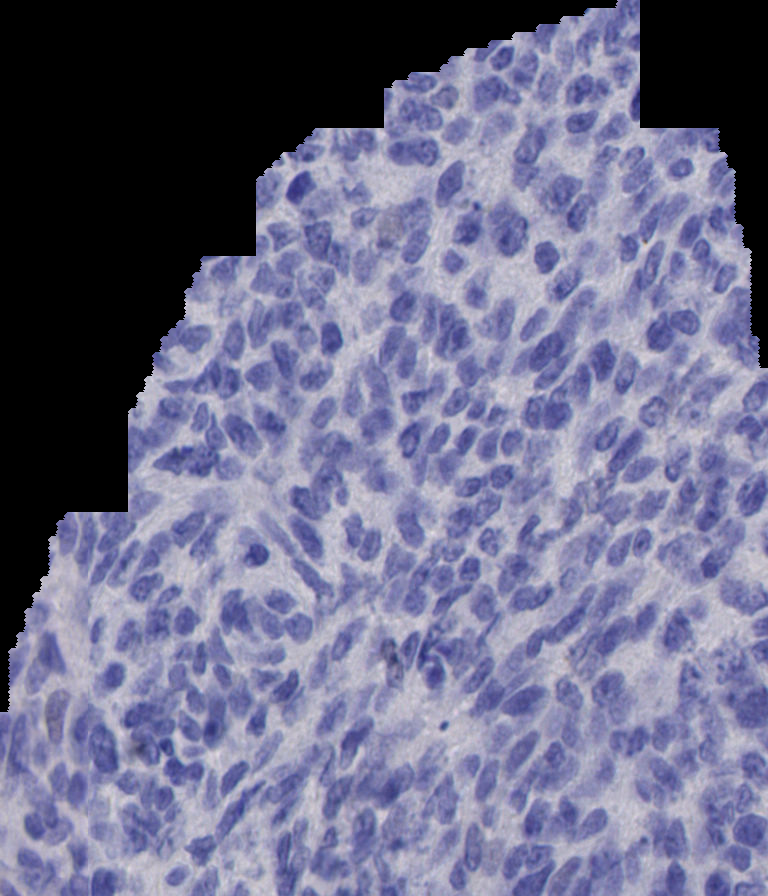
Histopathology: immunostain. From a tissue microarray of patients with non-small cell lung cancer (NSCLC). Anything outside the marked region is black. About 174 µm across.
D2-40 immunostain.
{"tissue": "tumor"}